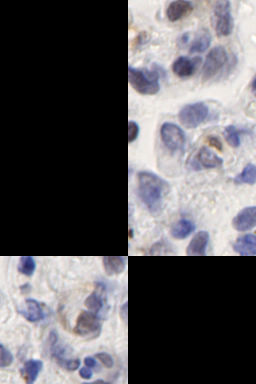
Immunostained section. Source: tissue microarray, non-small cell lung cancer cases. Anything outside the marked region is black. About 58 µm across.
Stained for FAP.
Tissue type: alveoli.